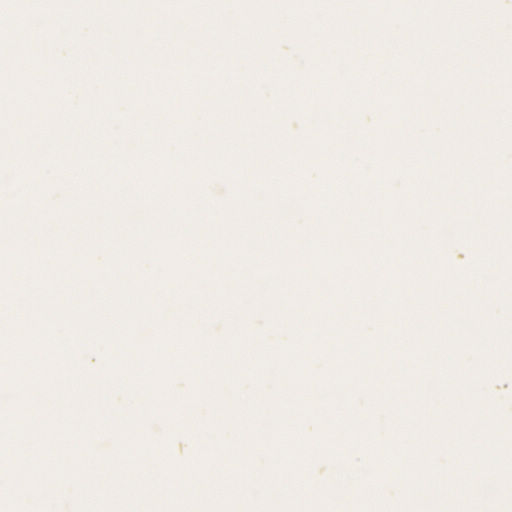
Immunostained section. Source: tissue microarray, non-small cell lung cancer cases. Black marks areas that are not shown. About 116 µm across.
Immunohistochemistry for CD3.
Labeled "background".